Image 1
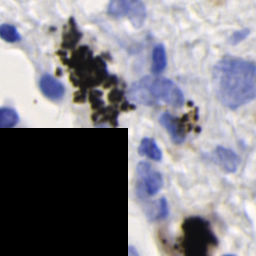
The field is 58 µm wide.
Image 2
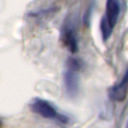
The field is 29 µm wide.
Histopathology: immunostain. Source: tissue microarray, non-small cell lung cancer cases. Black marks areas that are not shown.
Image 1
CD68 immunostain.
Alveolar tissue.
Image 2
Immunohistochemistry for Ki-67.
The region was marked as alveolar tissue.